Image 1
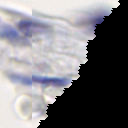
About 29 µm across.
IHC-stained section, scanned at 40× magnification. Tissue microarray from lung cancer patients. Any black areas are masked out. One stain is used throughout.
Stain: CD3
Tissue: alveoli
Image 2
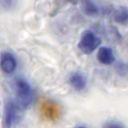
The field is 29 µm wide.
Tissue: alveoli